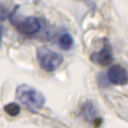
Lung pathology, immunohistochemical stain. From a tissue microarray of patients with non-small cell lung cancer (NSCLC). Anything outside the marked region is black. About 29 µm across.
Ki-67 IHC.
Predominantly alveoli.